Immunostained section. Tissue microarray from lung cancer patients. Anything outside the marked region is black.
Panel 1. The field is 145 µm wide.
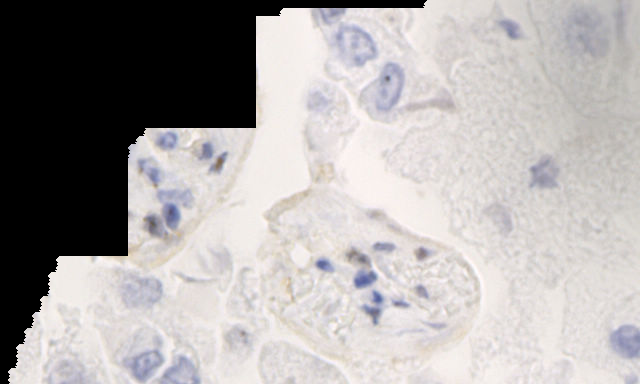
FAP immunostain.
This field shows tumor tissue.
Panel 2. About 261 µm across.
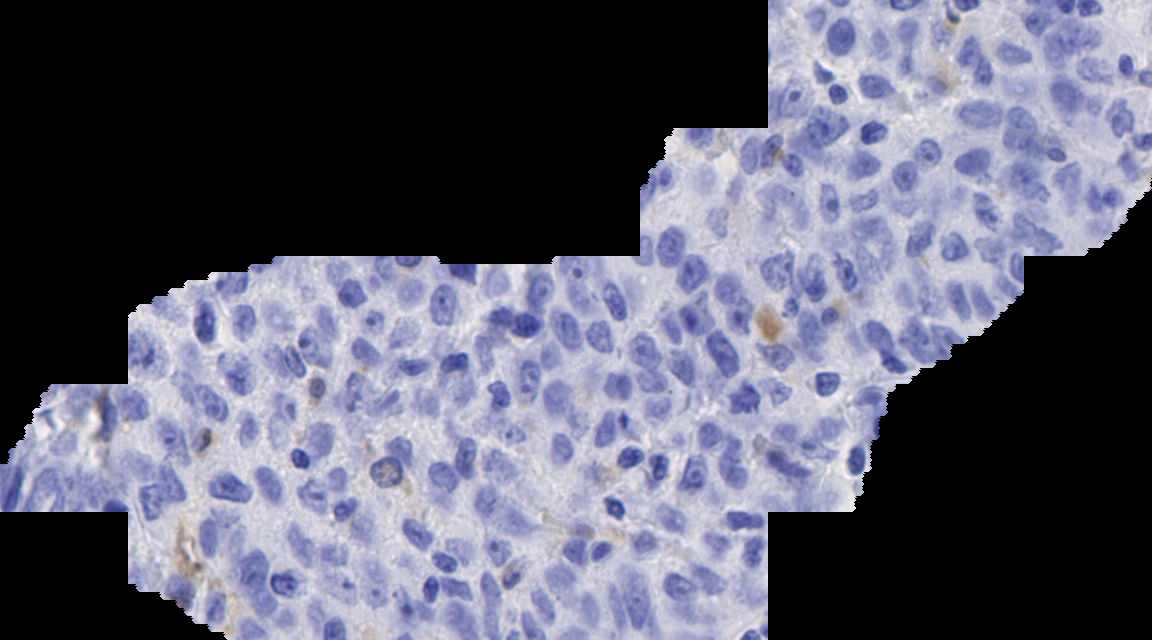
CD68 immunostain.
Tumor tissue.
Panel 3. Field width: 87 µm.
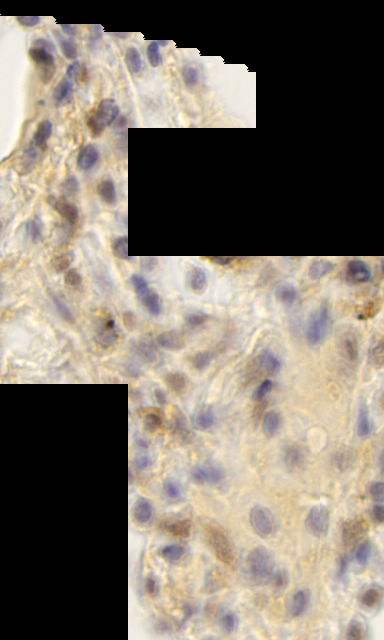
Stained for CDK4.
This field shows alveoli.